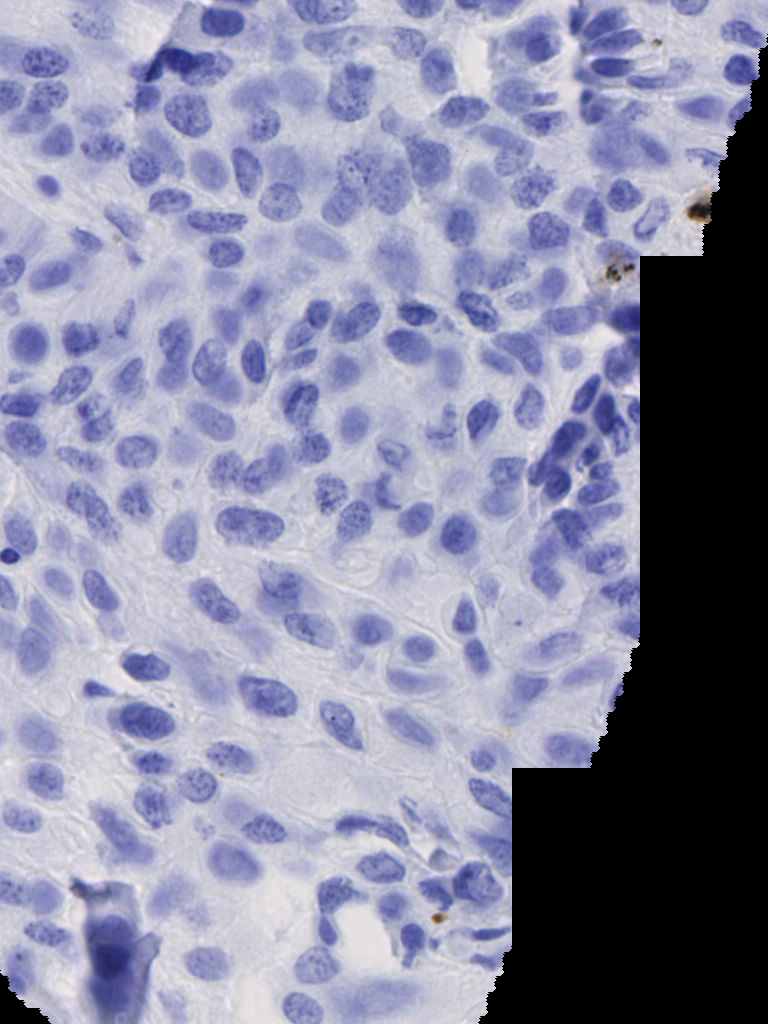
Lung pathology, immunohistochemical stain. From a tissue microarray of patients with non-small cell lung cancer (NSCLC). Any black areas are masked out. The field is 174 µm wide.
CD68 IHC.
Tumor tissue.